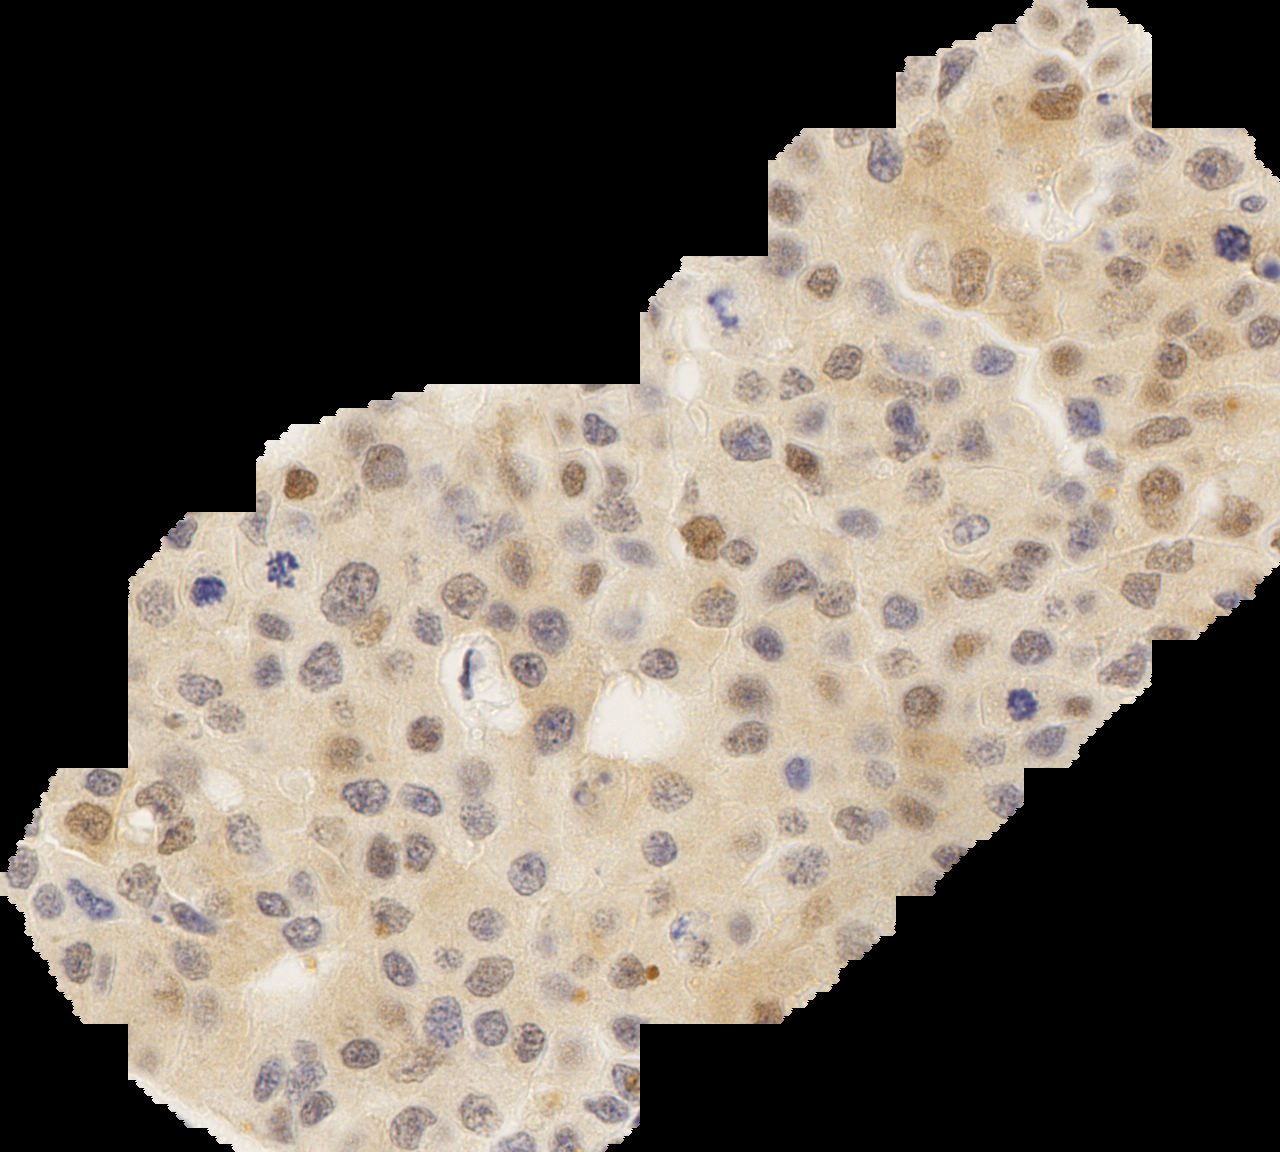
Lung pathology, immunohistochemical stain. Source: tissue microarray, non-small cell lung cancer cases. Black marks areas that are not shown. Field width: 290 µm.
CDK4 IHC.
The region was marked as tumor.